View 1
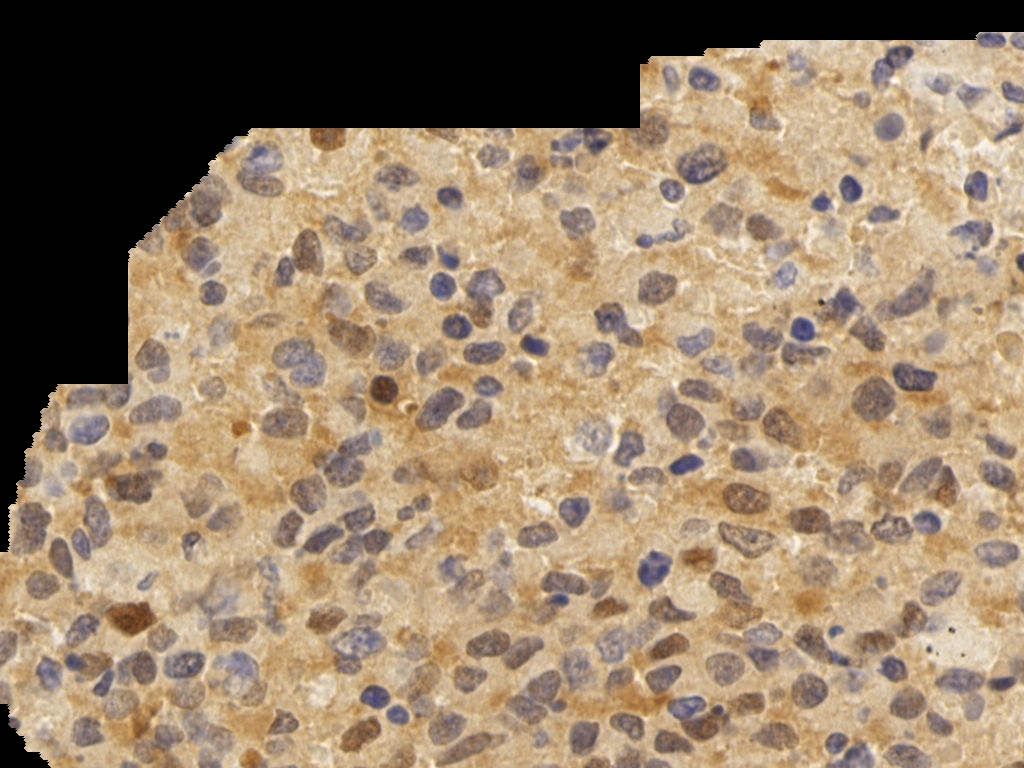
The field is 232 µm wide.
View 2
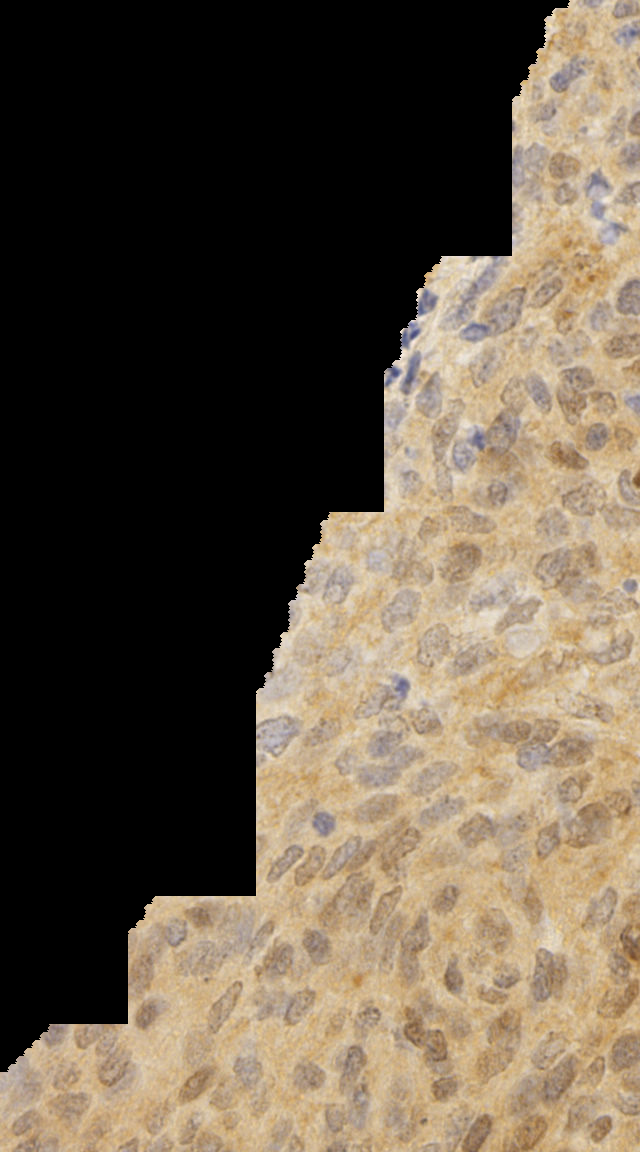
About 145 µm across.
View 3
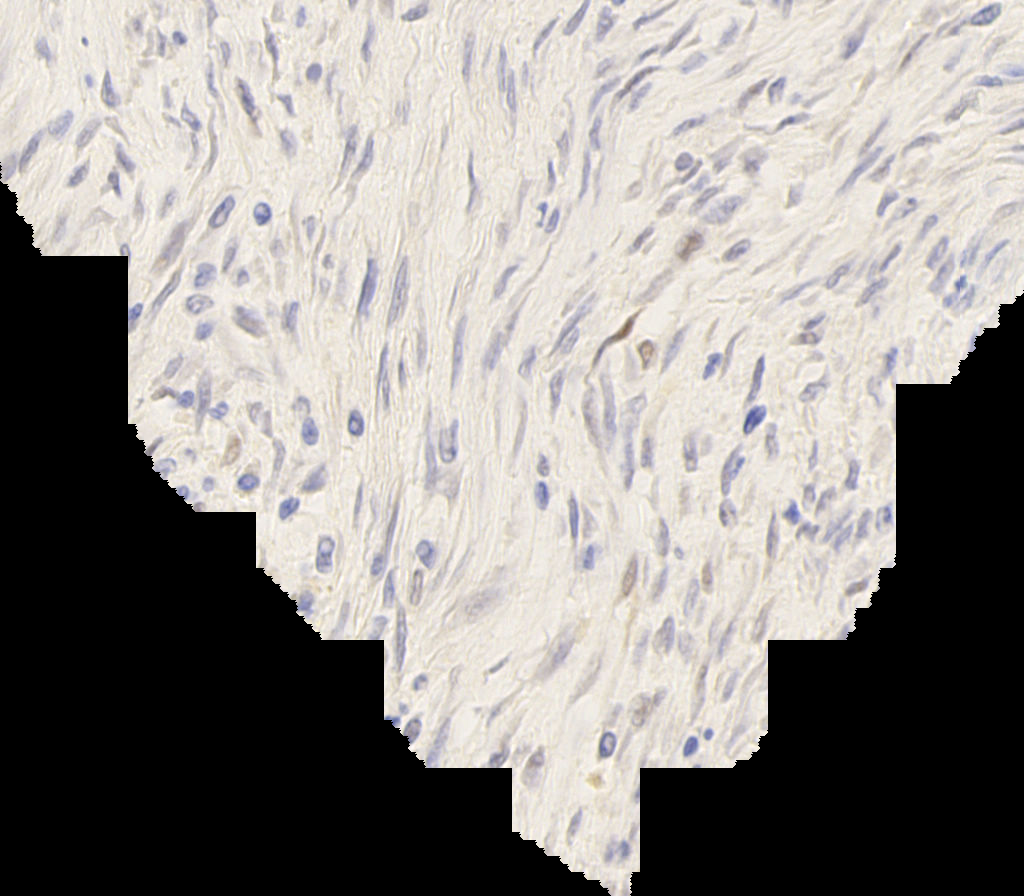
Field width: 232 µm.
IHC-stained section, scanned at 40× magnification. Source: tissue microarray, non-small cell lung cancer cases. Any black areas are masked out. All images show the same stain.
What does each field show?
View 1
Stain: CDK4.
Tumor.
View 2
Tumor.
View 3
Stromal tissue.